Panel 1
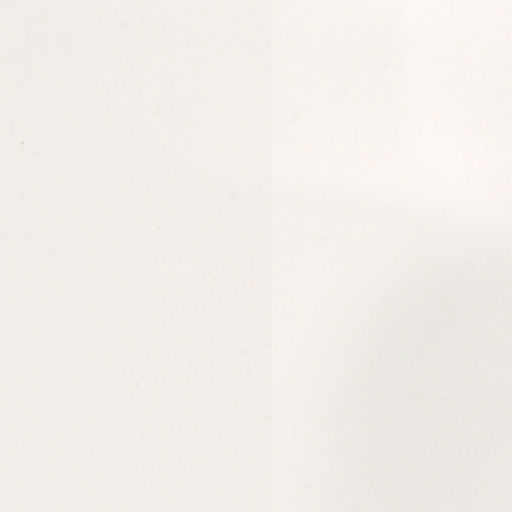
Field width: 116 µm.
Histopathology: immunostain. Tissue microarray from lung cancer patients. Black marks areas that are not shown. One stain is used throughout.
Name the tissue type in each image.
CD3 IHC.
Background.
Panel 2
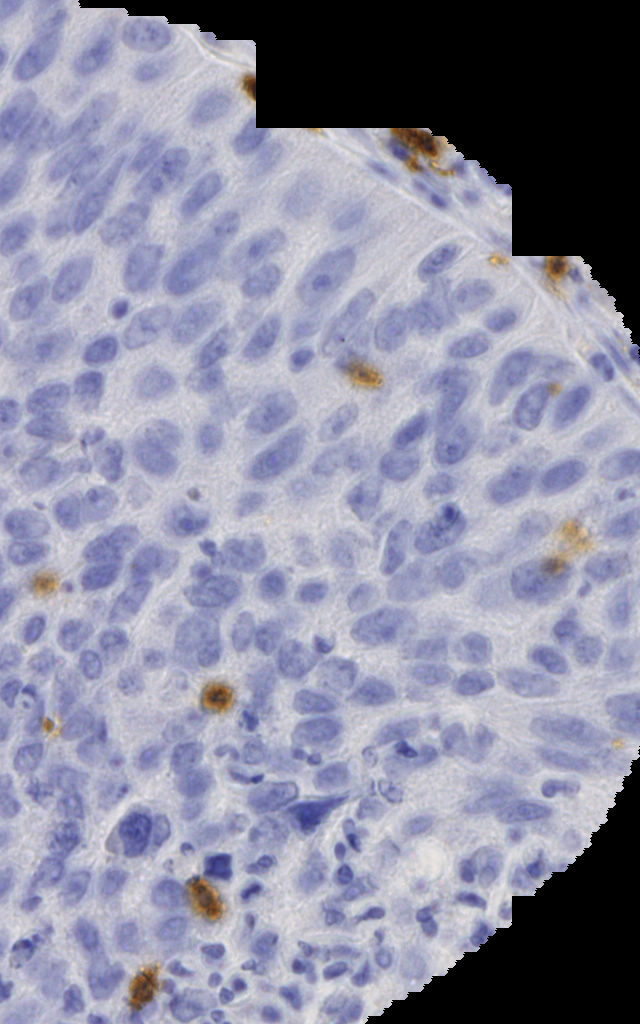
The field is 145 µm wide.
Tumor cells.
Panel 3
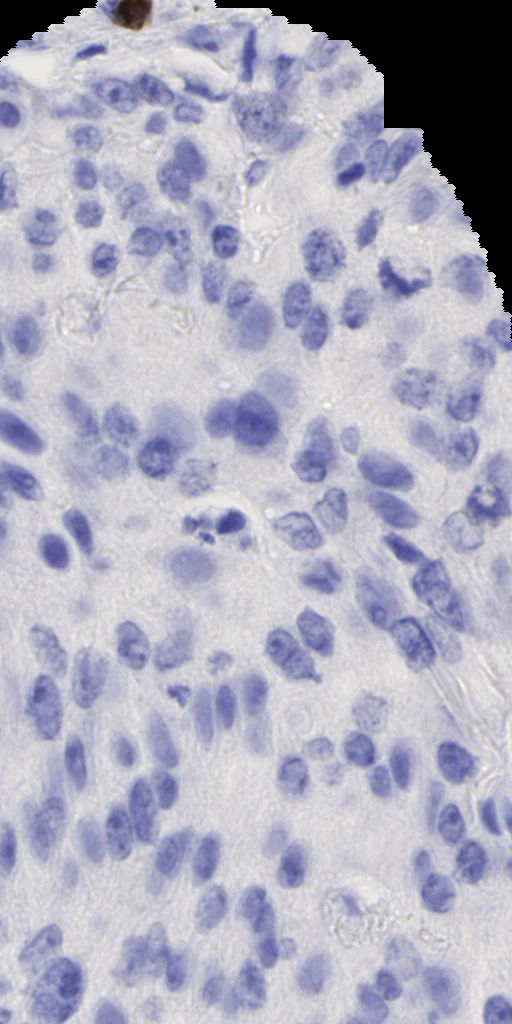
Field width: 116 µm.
Tumor cells.
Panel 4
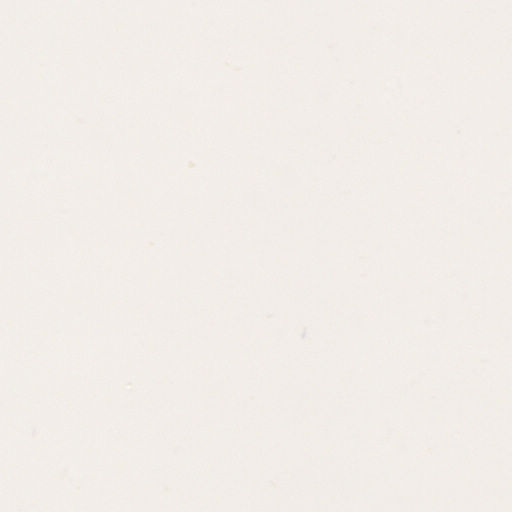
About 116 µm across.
Background.